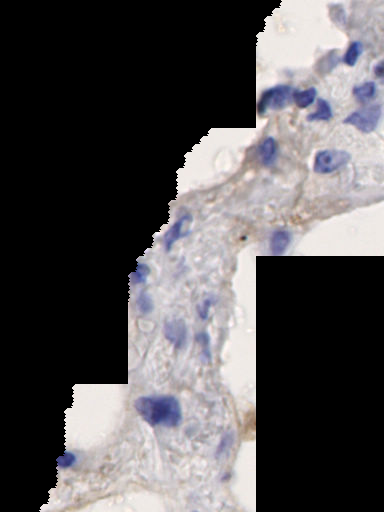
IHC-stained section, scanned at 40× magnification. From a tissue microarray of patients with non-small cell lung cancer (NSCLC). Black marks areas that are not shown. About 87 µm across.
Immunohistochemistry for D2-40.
{"tissue": "alveoli"}